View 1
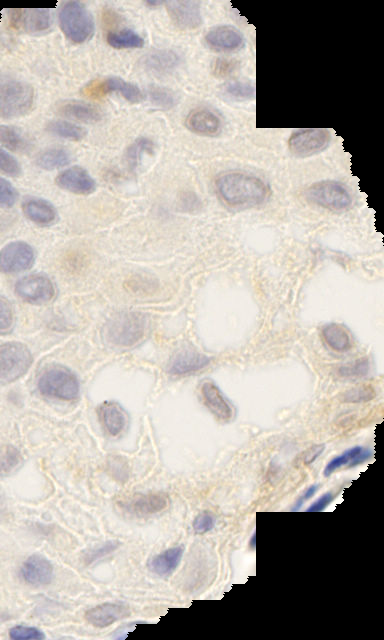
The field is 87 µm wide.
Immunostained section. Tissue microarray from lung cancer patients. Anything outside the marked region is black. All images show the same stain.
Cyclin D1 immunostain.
{"tissue": "tumor"}
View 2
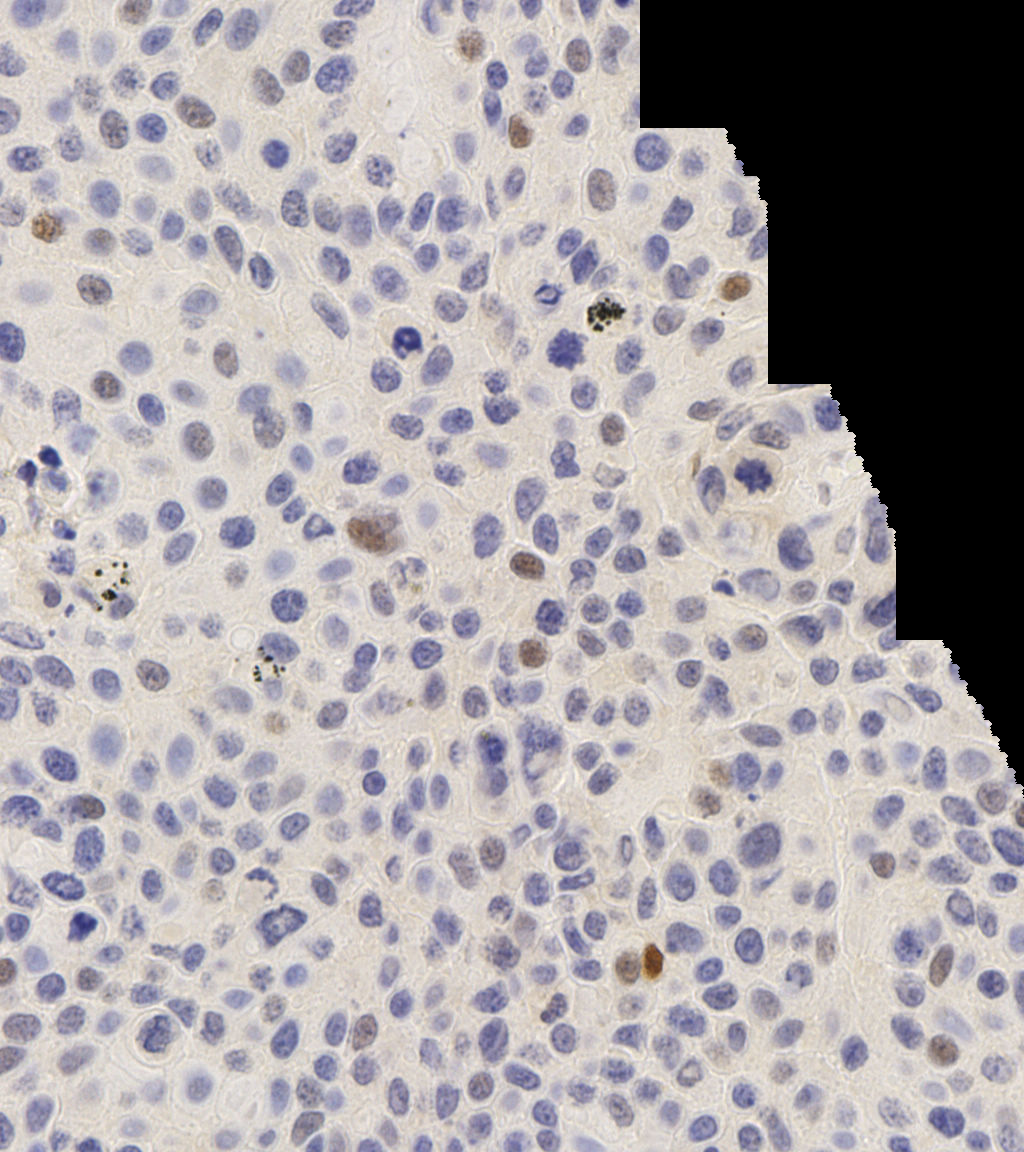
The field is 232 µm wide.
{"tissue": "tumor"}
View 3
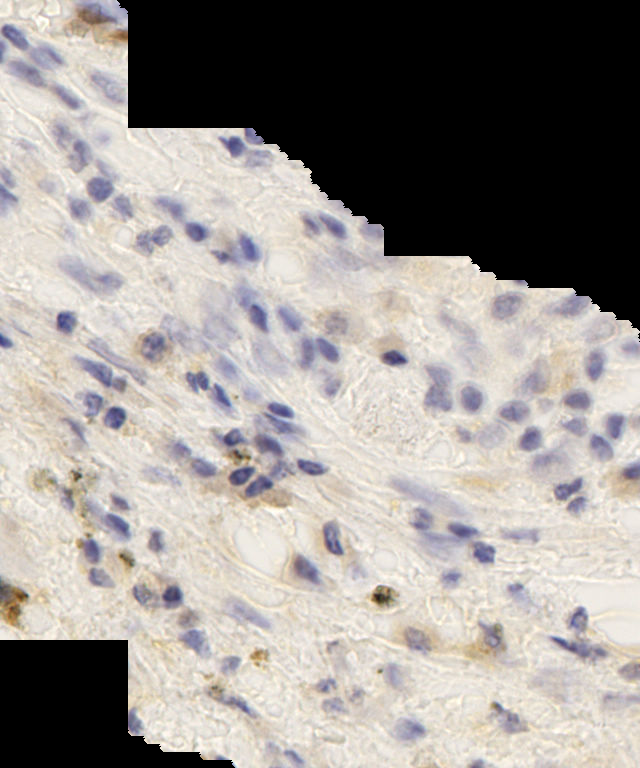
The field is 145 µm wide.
{"tissue": "stroma"}